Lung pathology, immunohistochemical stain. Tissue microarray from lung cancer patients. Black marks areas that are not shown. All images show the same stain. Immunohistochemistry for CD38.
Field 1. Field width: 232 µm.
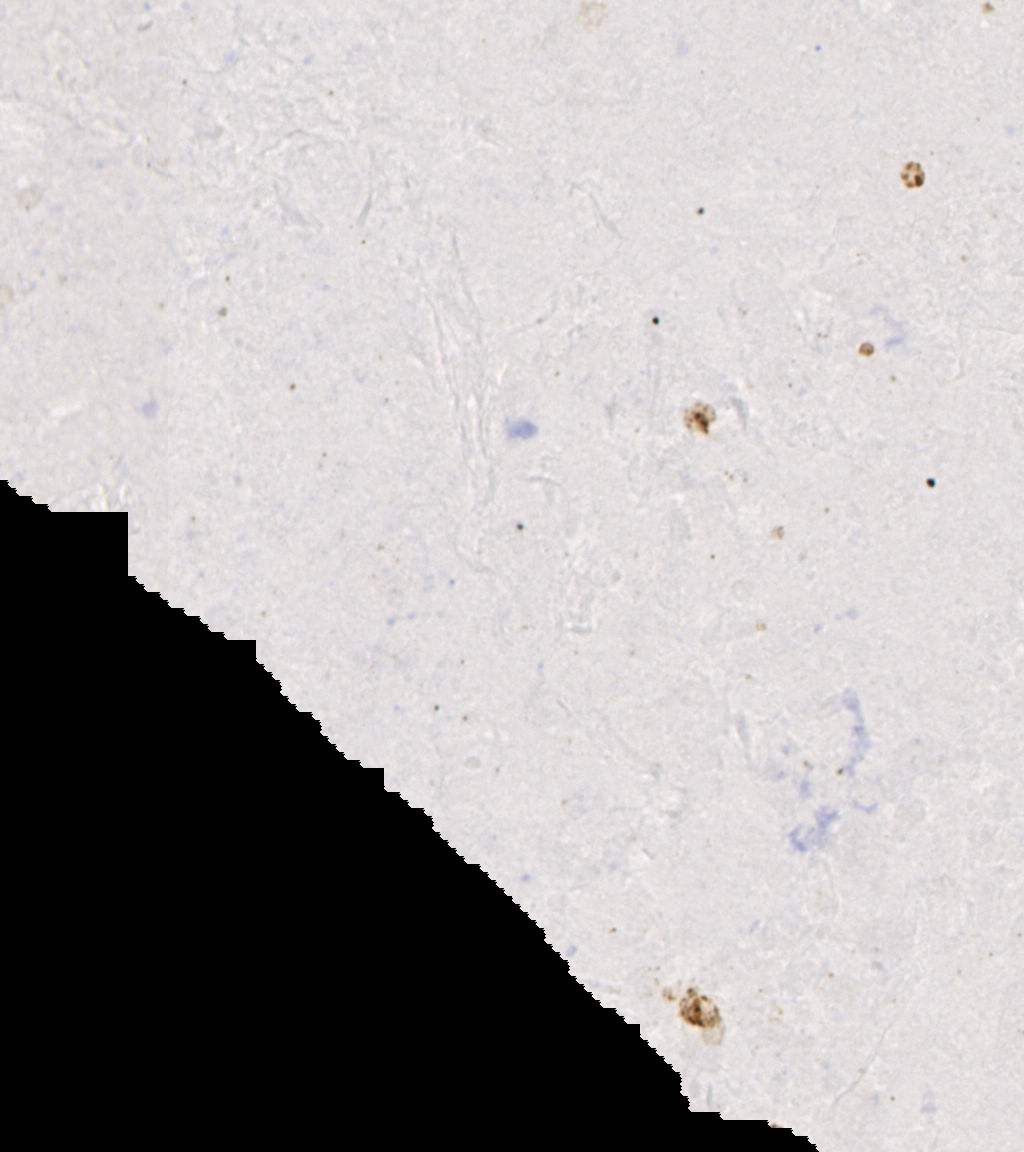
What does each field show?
Necrosis.
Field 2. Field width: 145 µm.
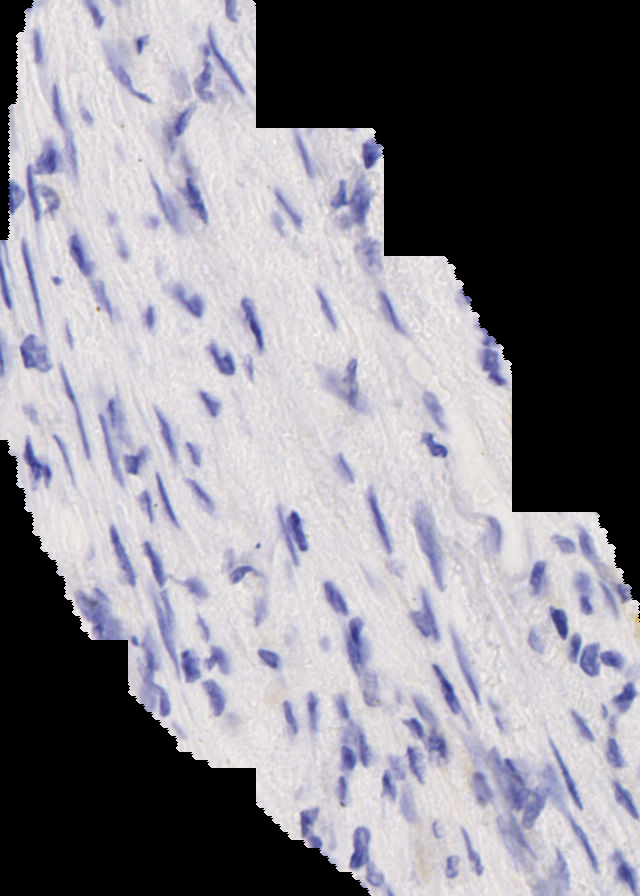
Stroma.
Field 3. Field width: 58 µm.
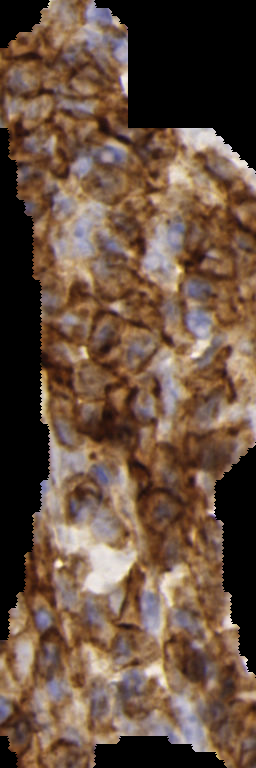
Immune cells.
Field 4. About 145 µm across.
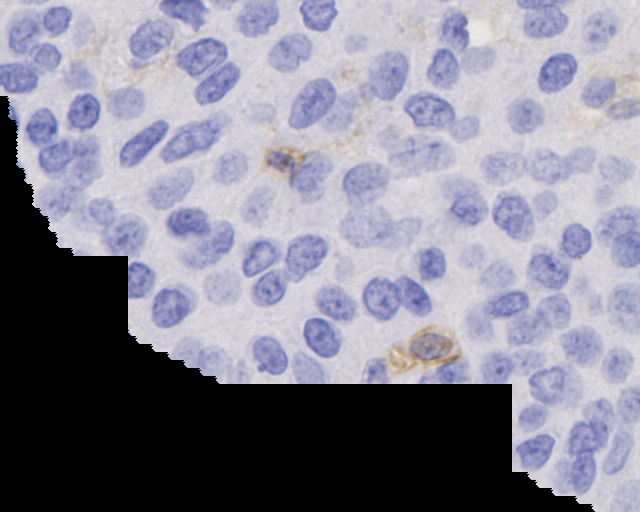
Tumor tissue.